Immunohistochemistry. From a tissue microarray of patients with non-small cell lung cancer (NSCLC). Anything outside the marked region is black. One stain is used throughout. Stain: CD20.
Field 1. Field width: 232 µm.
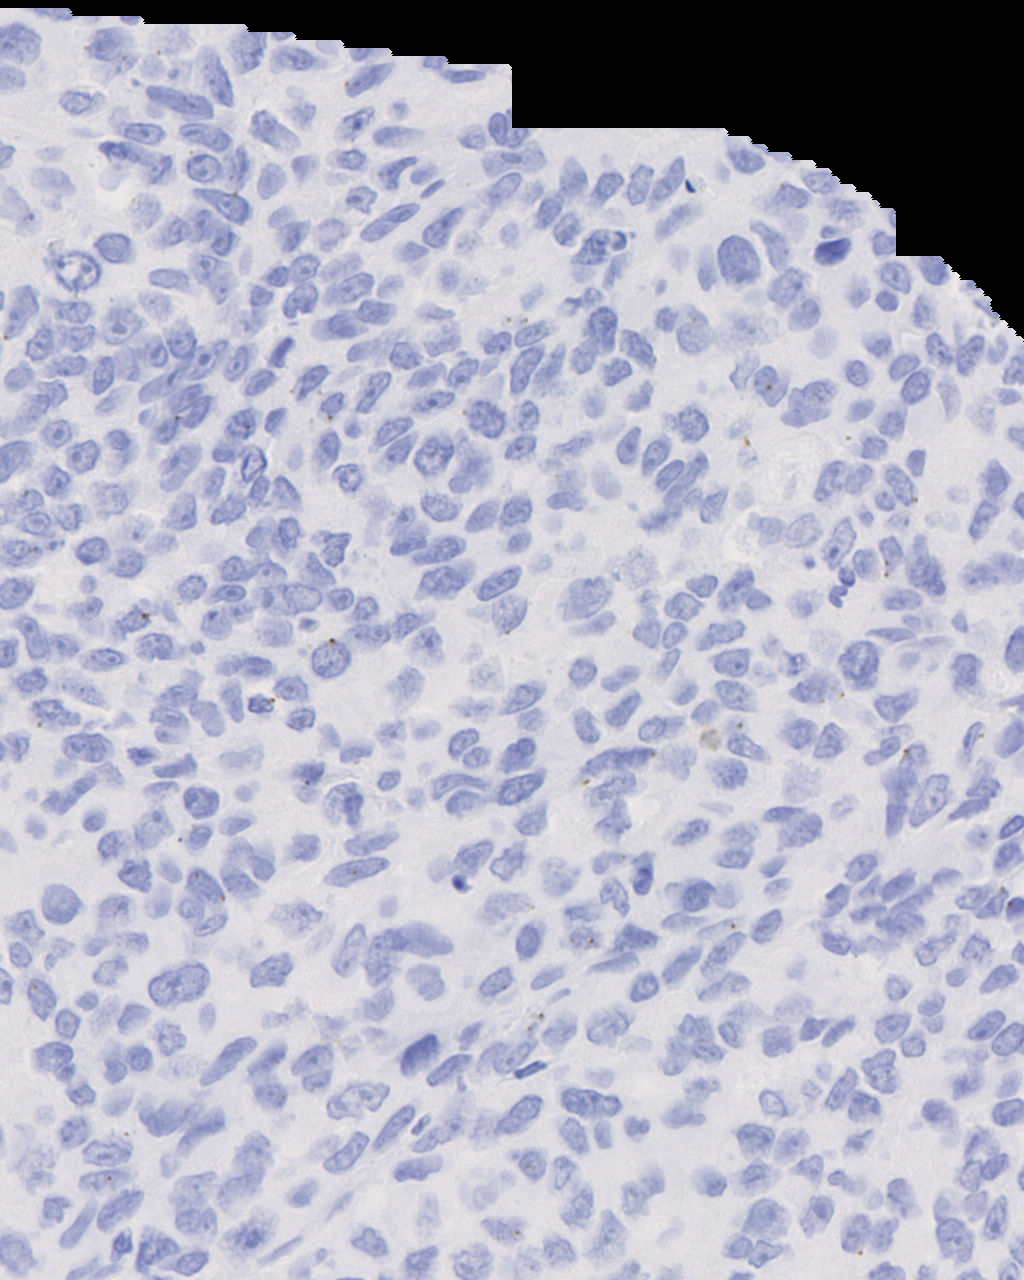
The field consists mainly of tumor cells.
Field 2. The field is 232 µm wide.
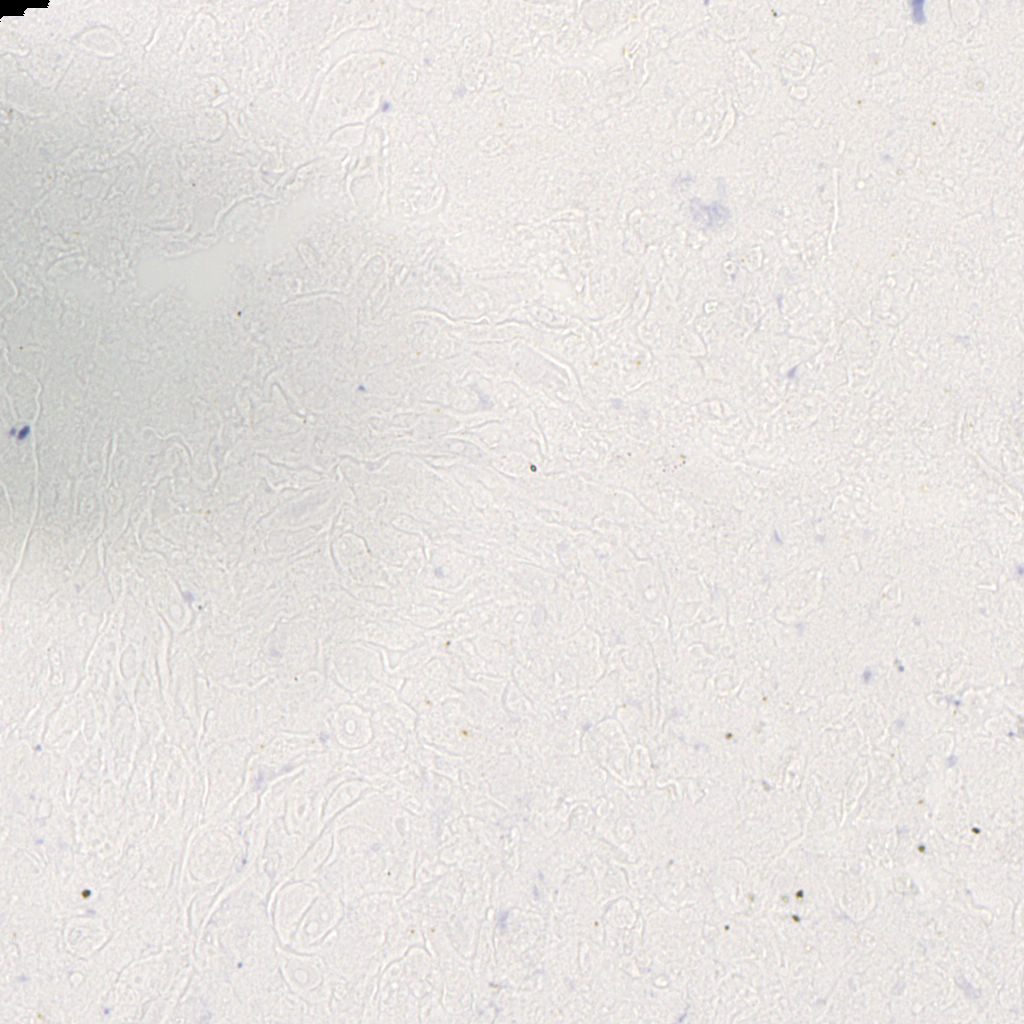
The field consists mainly of necrosis.
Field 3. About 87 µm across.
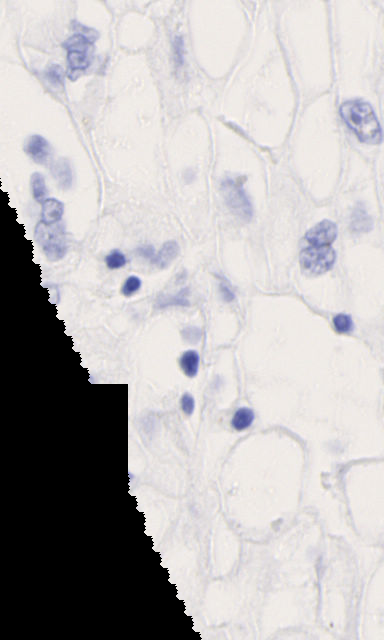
The field consists mainly of tumor cells.